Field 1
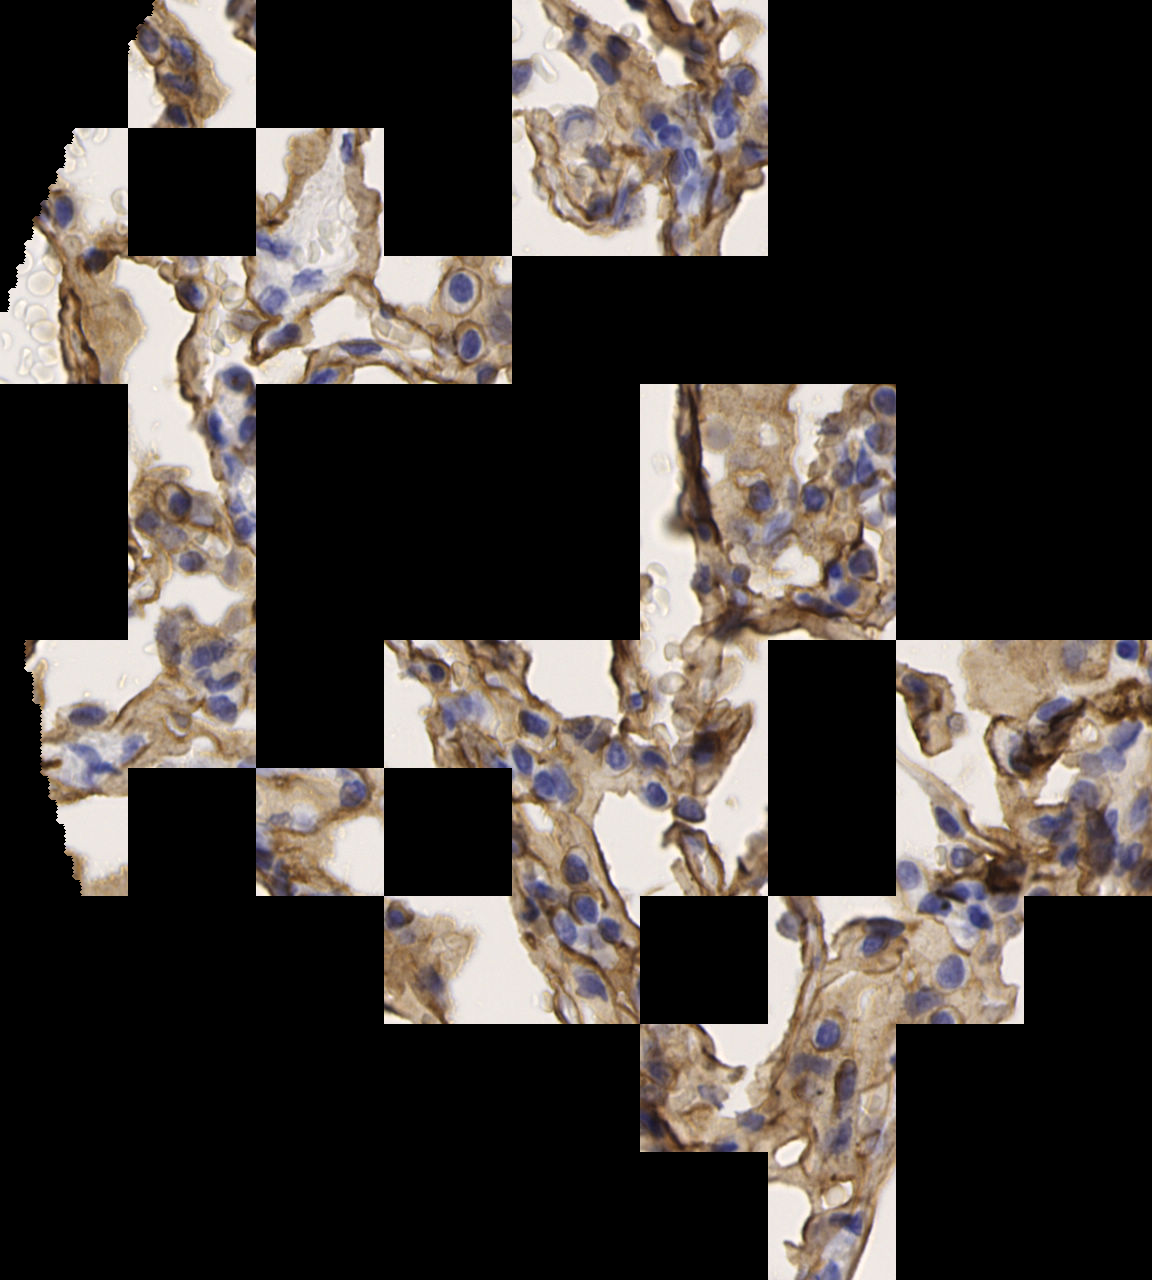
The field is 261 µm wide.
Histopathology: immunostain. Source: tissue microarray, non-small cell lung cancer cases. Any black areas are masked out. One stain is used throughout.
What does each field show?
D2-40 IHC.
Alveoli.
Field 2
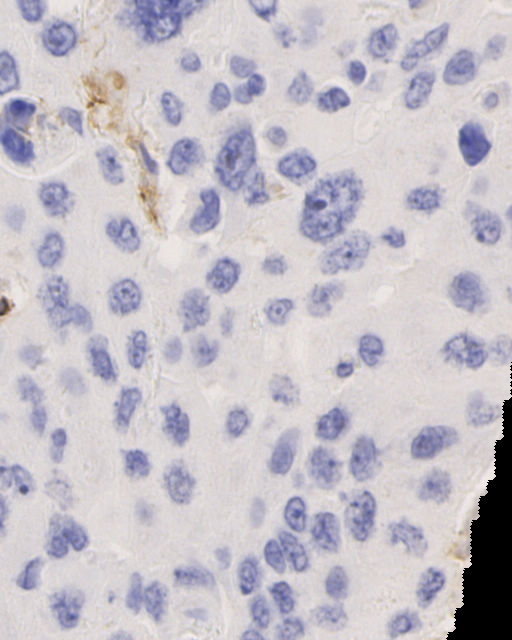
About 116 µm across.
Tumor cells.